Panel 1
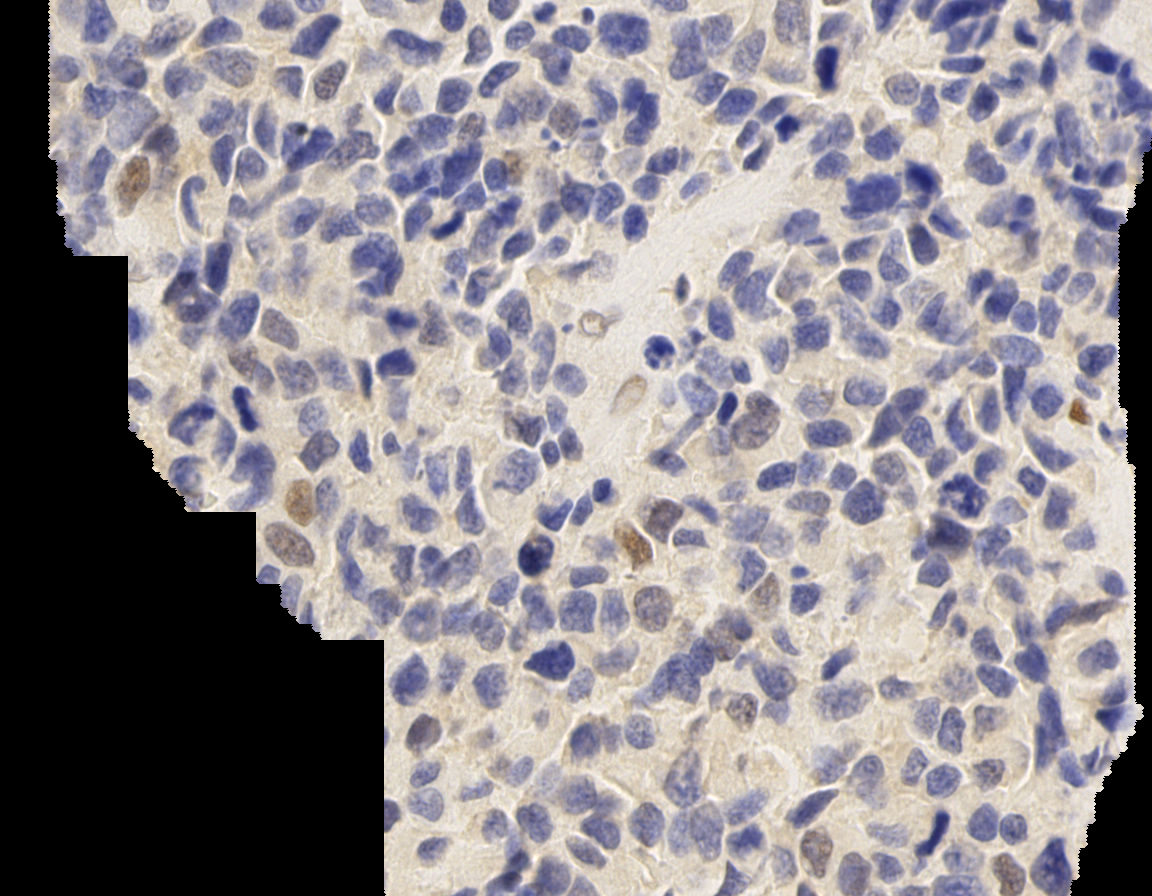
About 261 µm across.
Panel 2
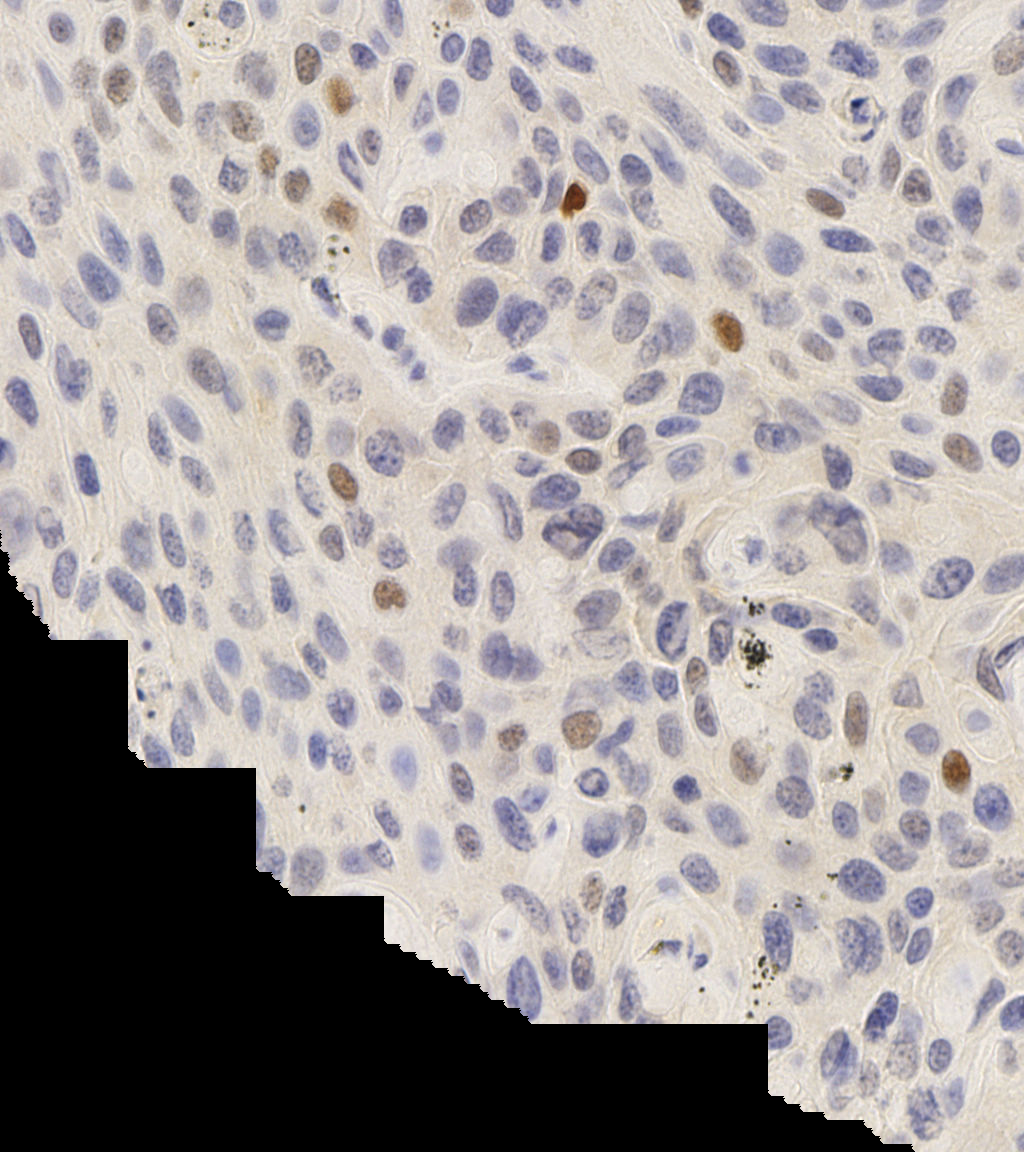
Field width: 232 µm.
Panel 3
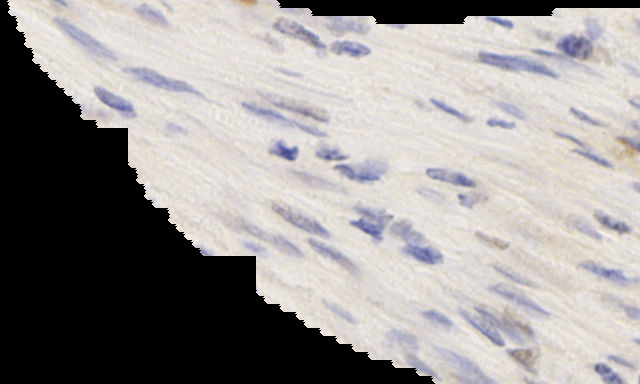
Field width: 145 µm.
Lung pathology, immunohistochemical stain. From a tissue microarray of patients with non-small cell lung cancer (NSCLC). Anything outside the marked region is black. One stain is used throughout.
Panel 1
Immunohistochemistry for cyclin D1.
Tumor.
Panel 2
Tissue type: tumor.
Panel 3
The region was marked as stromal tissue.